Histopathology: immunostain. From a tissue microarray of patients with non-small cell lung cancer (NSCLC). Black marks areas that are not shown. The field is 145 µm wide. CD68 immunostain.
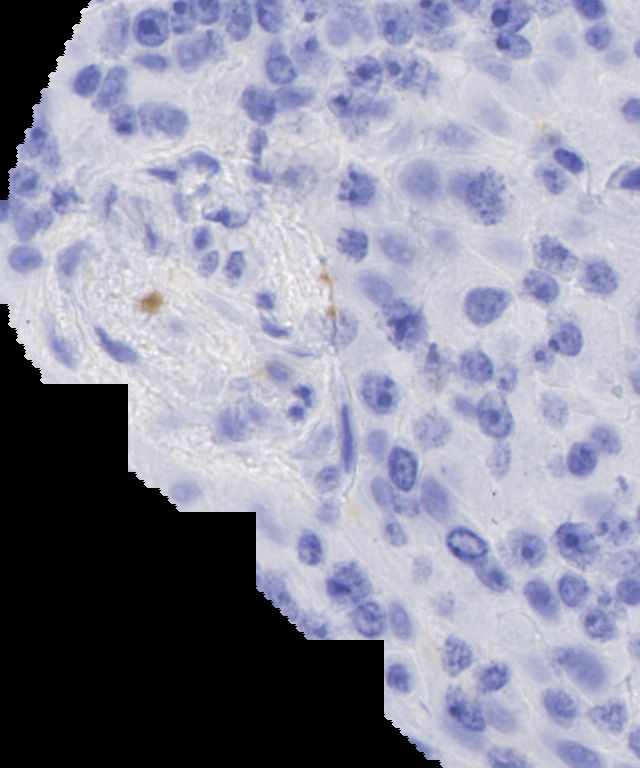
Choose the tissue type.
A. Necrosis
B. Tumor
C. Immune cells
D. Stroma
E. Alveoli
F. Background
B. Tumor